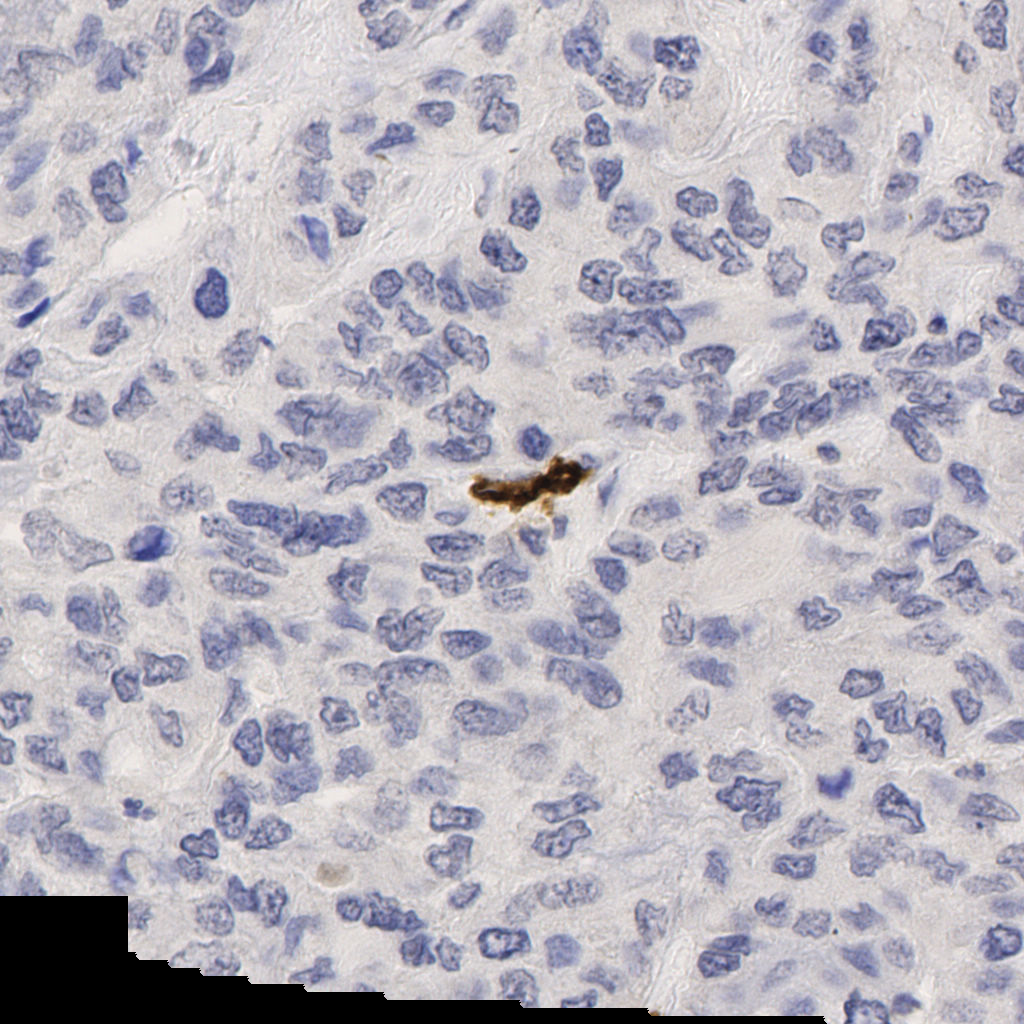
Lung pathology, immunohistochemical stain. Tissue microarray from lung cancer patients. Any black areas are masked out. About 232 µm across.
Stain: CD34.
{"tissue": "tumor"}